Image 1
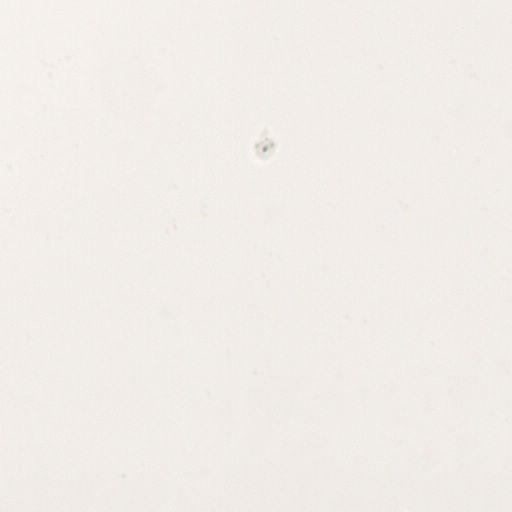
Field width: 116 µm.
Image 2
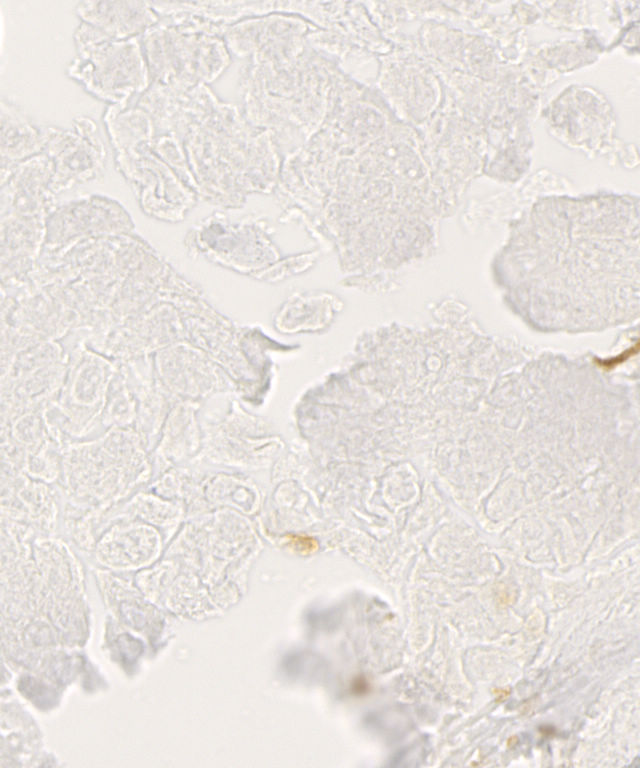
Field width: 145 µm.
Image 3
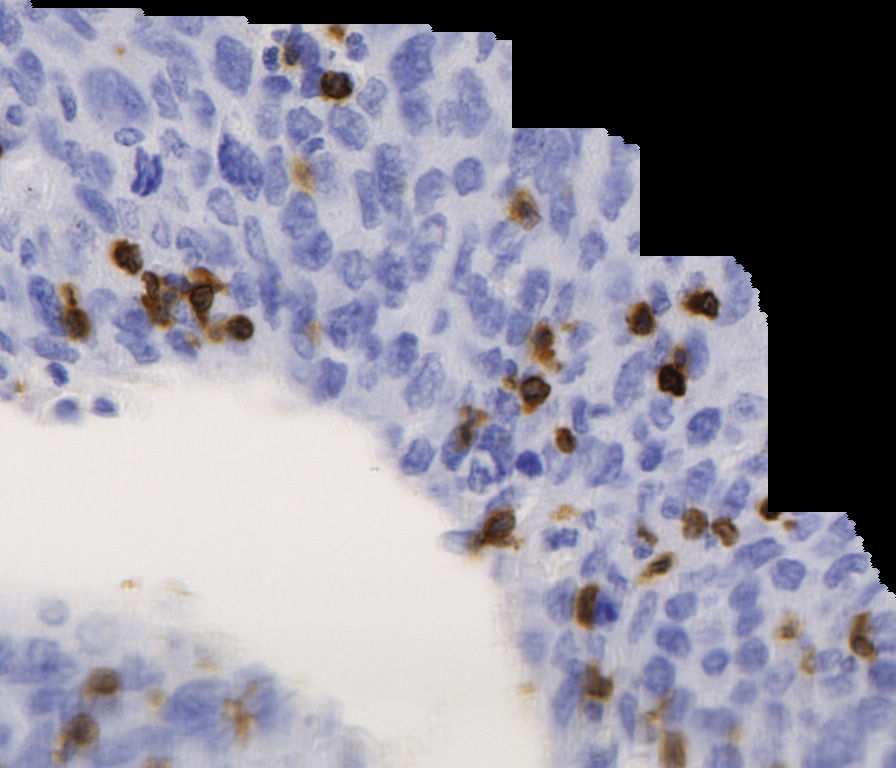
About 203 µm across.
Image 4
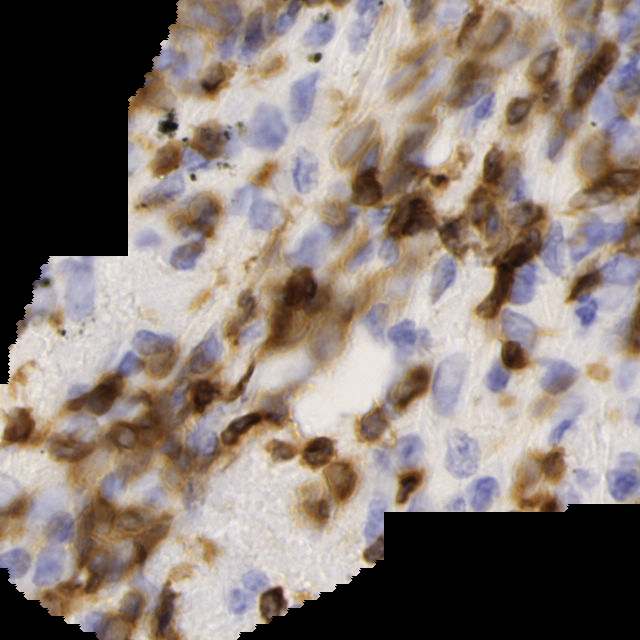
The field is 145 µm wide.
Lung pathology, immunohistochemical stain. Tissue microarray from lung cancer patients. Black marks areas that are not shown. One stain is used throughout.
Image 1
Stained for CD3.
Labeled "background".
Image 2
The field consists mainly of necrotic tissue.
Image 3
Tissue type: tumor tissue.
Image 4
Tissue type: immune cells.